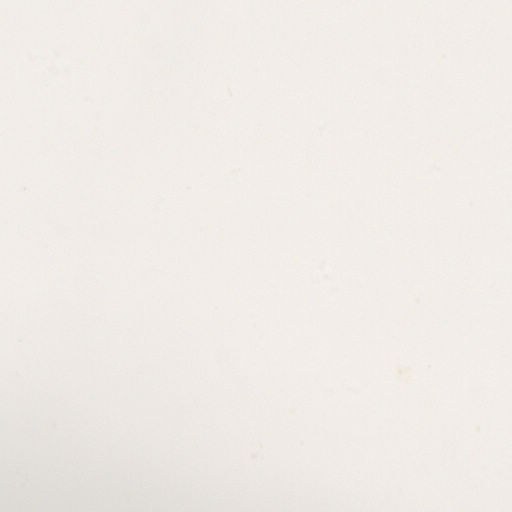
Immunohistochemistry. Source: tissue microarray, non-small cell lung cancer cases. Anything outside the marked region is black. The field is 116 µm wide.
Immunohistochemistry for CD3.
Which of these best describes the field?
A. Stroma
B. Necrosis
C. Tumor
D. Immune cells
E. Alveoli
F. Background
F. Background